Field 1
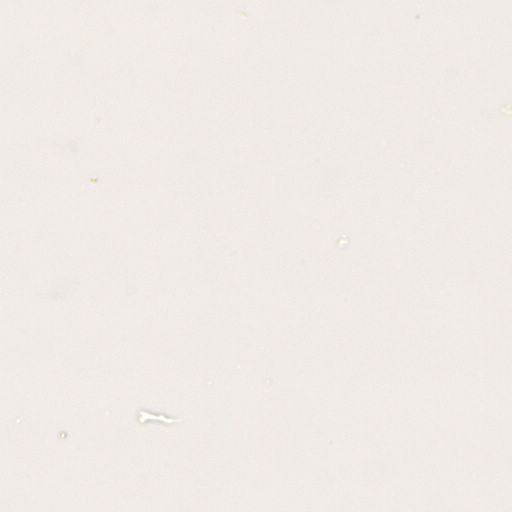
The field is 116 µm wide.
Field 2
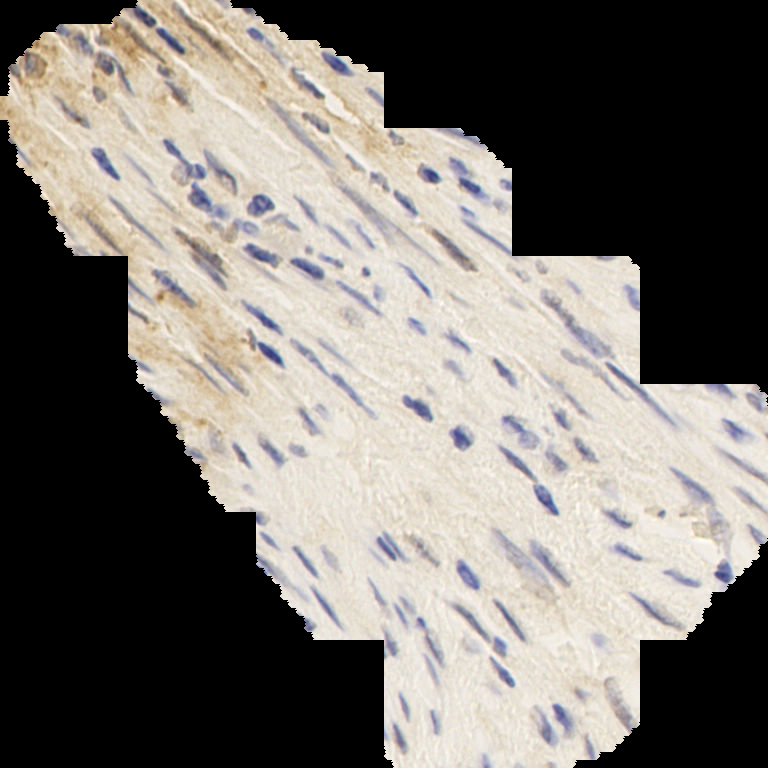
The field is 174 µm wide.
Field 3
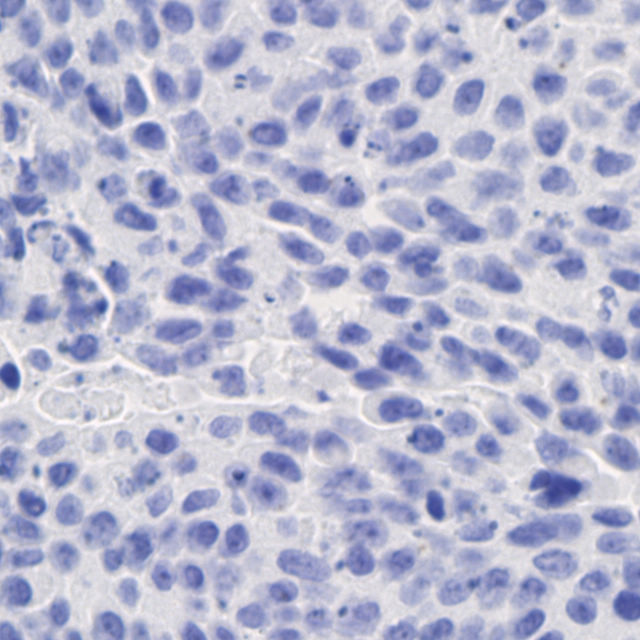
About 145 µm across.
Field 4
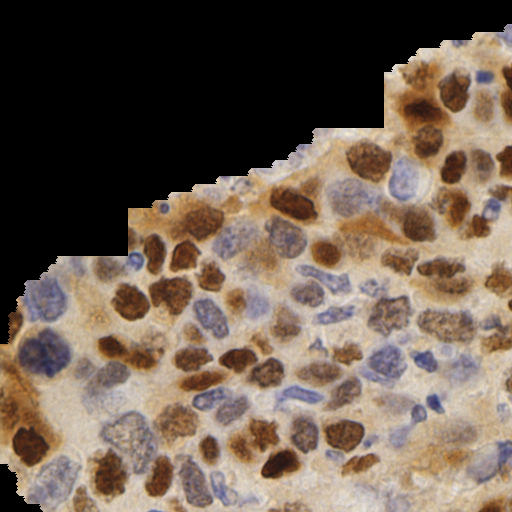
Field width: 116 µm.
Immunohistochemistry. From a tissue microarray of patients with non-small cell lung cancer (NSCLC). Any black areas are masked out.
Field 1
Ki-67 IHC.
Tissue type: background.
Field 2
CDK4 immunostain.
Predominantly stroma.
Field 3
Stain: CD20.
Predominantly tumor.
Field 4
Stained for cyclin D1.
This field shows tumor.